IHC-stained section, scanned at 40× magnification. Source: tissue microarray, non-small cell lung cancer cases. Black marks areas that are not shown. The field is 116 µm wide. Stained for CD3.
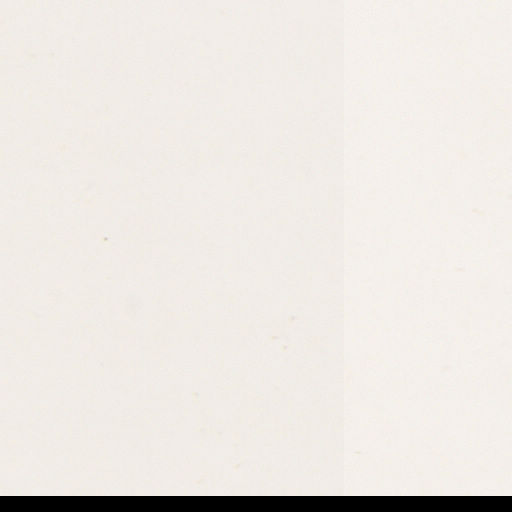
Labeled "background".